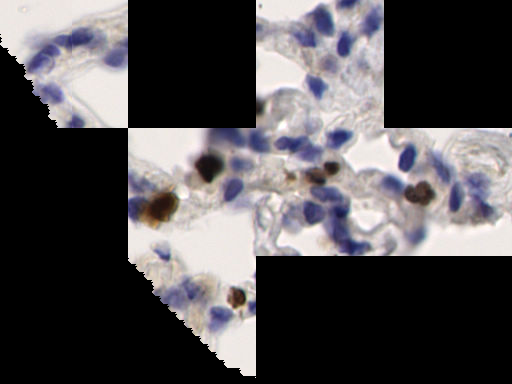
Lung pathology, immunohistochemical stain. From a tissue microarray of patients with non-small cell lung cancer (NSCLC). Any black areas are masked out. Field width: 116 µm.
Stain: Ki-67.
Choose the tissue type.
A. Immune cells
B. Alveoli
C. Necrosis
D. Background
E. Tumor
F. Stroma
B. Alveoli